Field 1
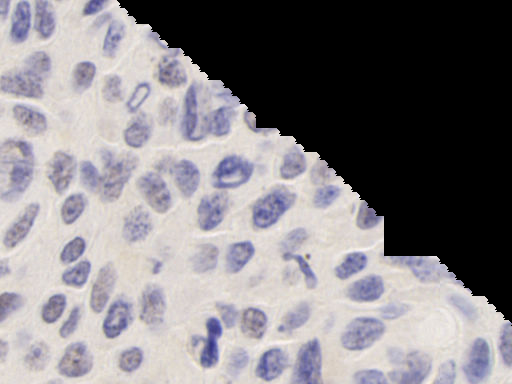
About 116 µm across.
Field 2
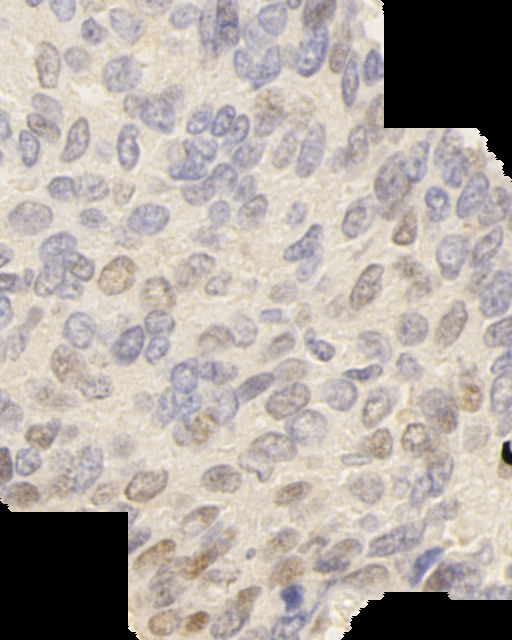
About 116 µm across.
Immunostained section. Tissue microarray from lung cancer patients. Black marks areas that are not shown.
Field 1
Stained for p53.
{"tissue": "tumor"}
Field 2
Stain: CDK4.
{"tissue": "tumor"}